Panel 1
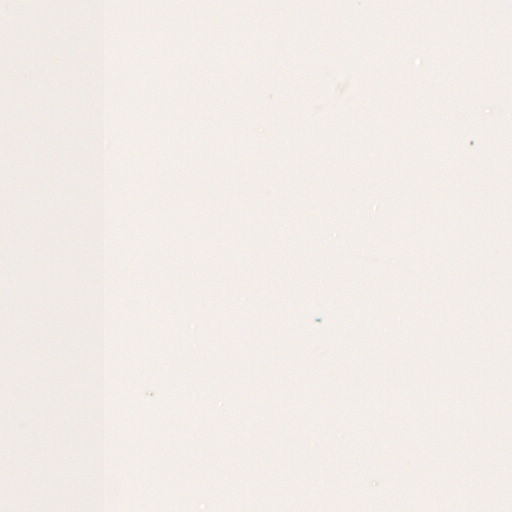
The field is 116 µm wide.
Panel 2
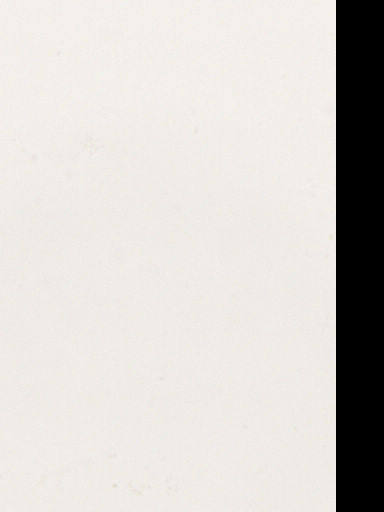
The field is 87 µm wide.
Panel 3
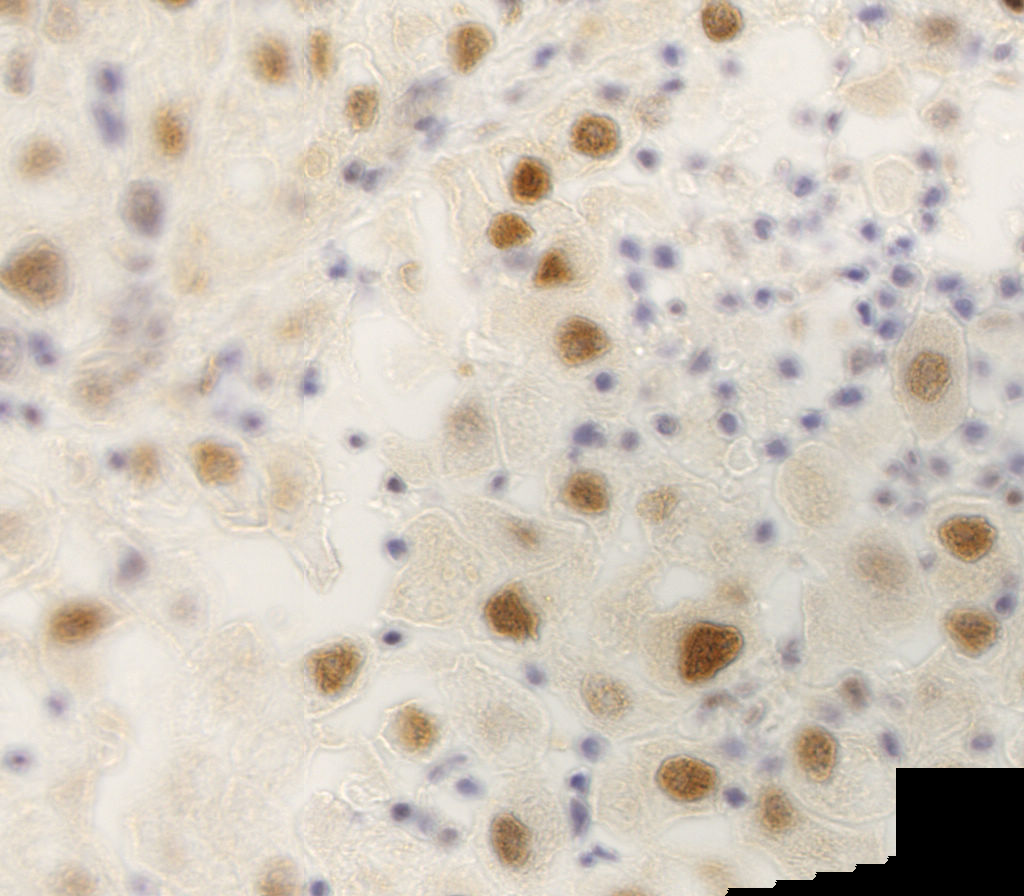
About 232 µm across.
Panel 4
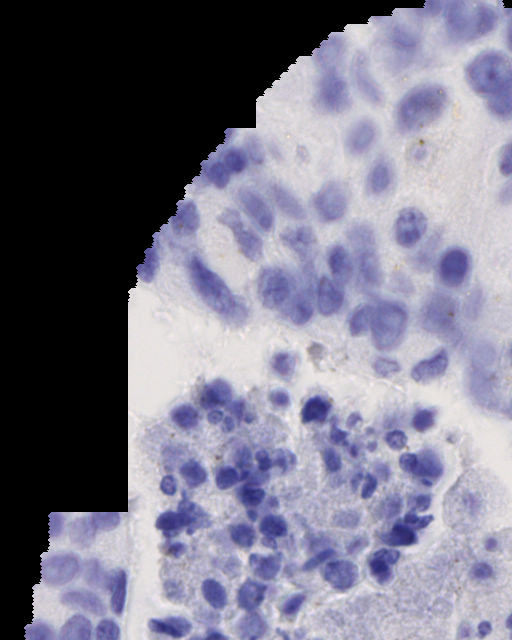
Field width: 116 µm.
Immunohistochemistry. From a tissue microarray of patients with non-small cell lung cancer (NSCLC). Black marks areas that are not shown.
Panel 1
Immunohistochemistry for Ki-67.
{"tissue": "background"}
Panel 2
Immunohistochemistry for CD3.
{"tissue": "background"}
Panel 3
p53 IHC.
{"tissue": "tumor"}
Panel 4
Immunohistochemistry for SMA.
{"tissue": "tumor"}